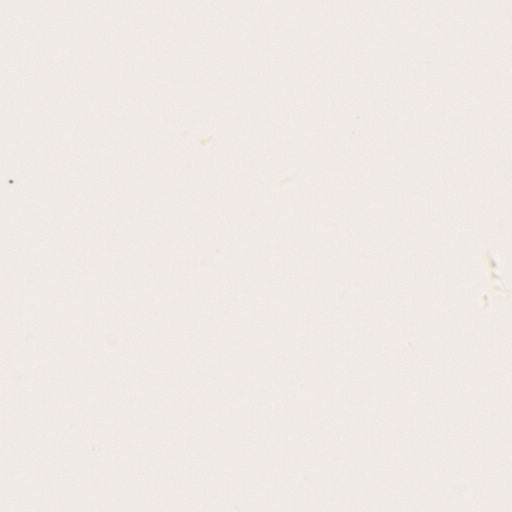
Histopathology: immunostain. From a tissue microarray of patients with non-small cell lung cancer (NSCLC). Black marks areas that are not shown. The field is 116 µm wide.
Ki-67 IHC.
Tissue type: background.